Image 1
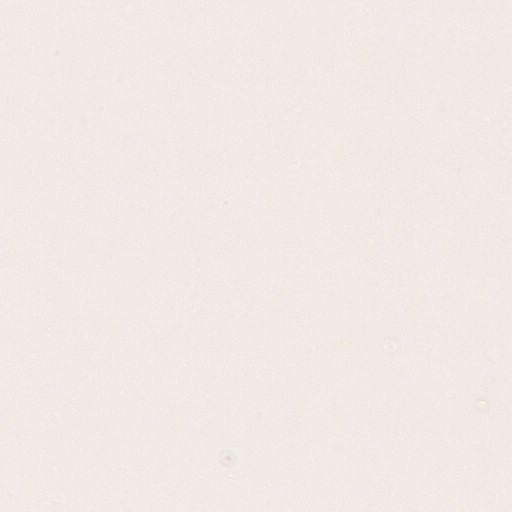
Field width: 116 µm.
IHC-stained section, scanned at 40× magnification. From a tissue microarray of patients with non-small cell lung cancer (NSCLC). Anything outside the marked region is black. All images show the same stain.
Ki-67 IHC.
Background.
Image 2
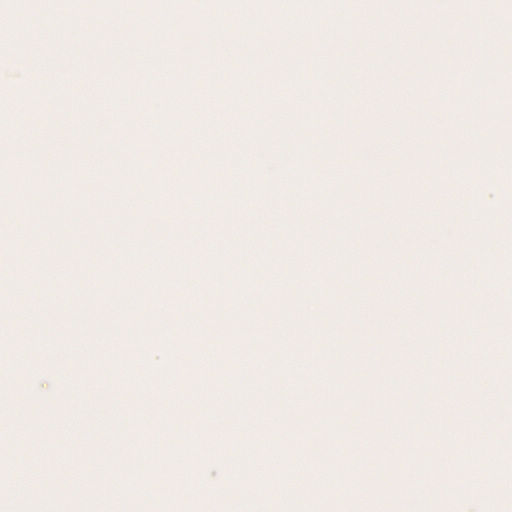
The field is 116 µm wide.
Labeled "background".
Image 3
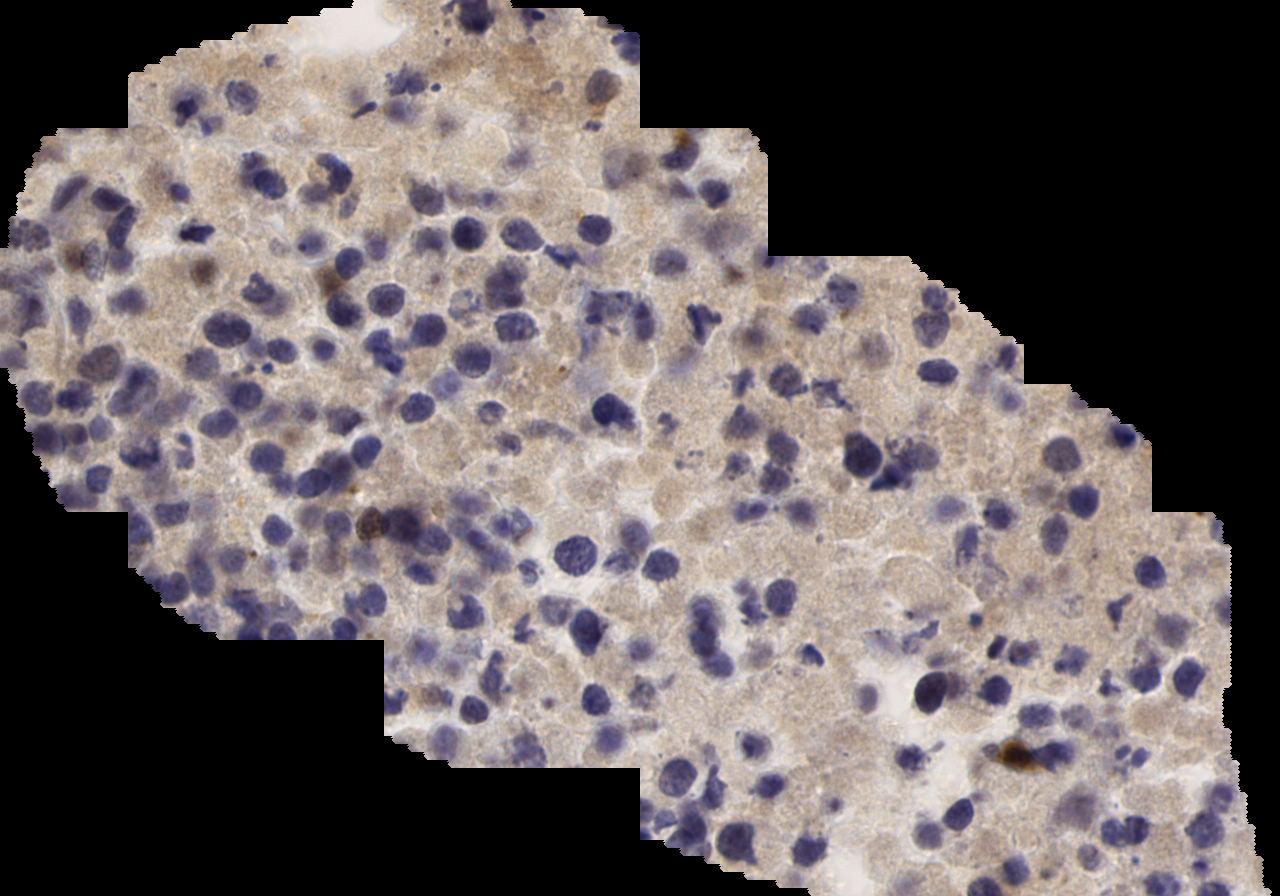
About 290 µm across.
The field consists mainly of necrotic tissue.
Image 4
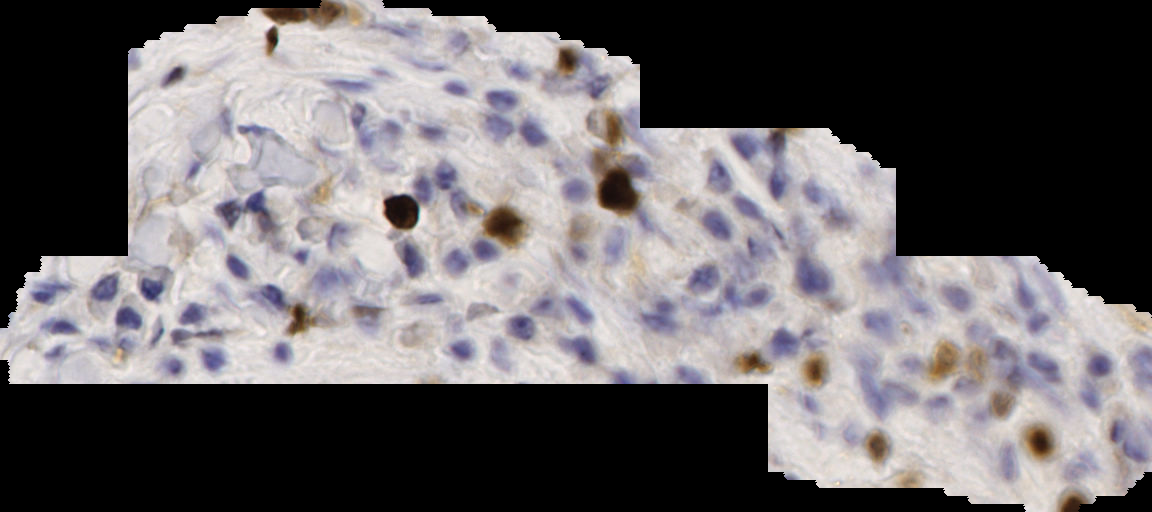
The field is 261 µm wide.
The region was marked as stromal tissue.